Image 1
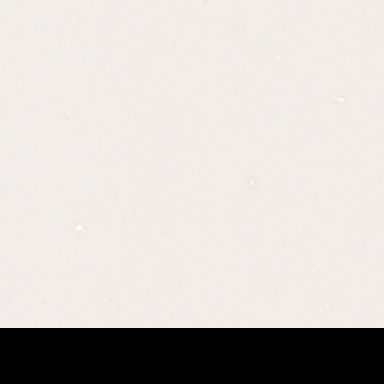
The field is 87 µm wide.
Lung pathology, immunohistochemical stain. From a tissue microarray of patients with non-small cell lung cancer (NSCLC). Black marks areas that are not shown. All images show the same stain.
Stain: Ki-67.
Tissue type: background.
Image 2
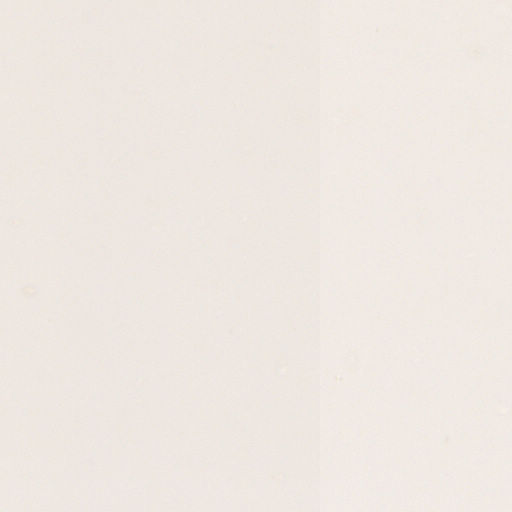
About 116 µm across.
Labeled "background".